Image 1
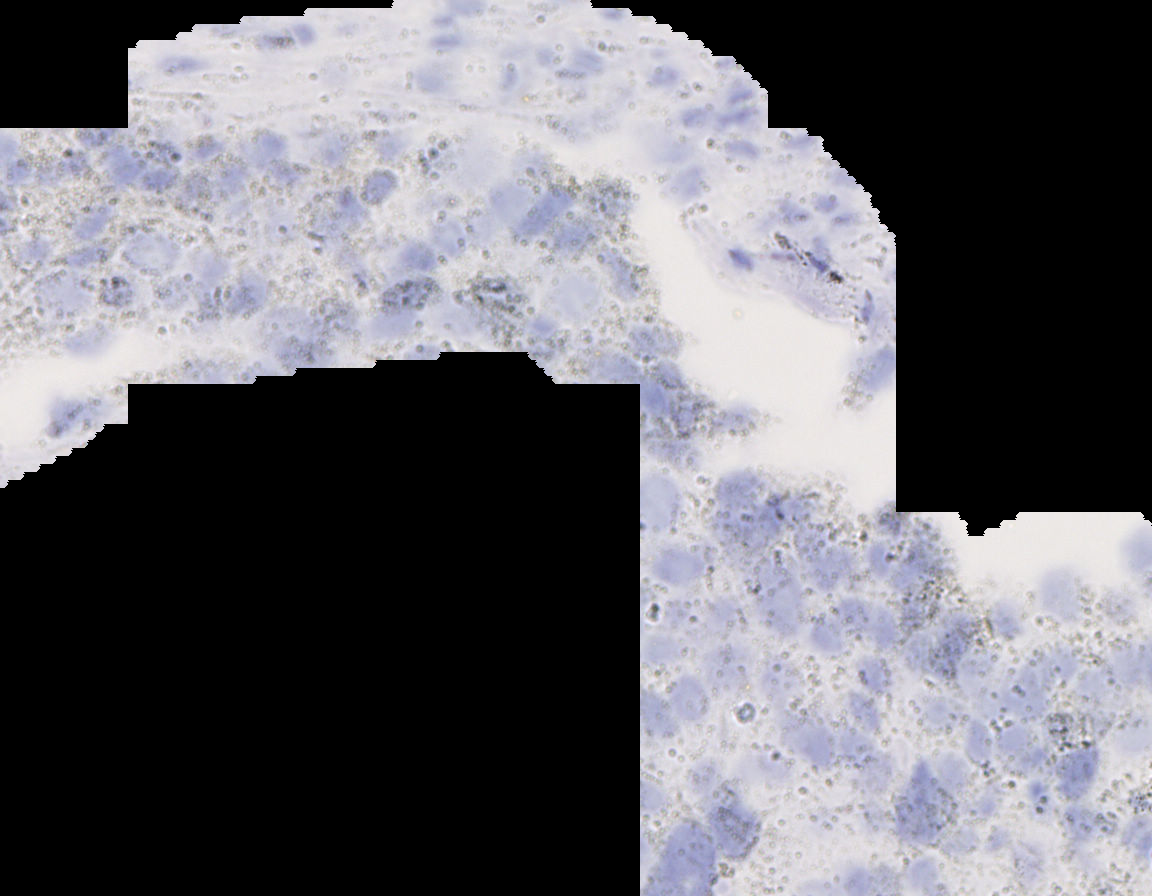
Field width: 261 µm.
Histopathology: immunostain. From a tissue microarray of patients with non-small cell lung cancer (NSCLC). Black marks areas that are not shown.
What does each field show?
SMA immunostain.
Tumor.
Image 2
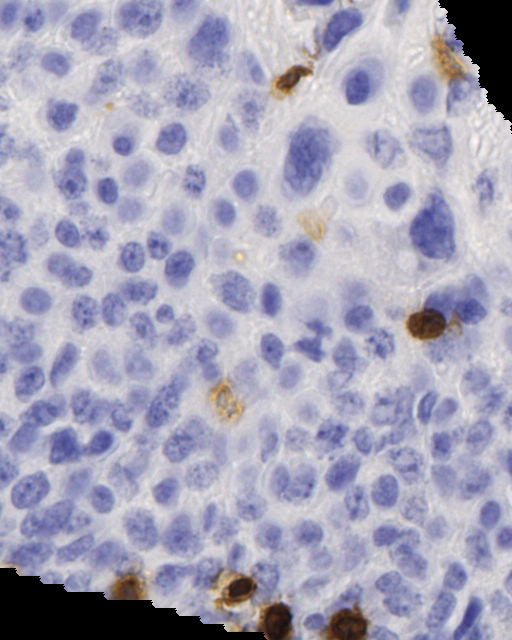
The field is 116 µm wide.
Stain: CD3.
Tumor.